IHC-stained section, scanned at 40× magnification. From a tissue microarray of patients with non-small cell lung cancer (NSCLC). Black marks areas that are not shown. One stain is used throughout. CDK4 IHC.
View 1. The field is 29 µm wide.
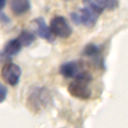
Tissue: alveoli
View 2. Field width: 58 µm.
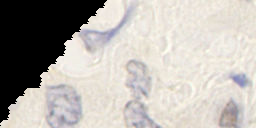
Tissue: tumor
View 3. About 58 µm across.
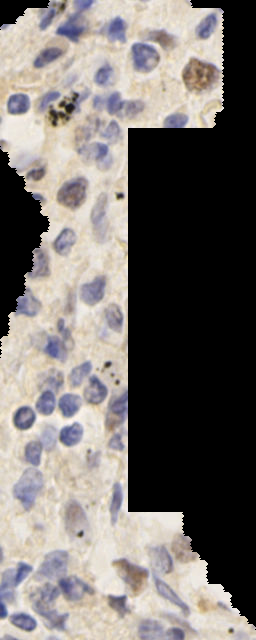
Tissue: stroma
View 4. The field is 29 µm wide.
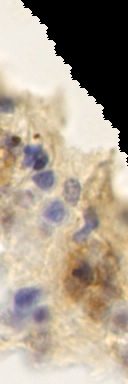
Tissue: alveoli